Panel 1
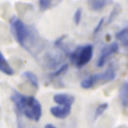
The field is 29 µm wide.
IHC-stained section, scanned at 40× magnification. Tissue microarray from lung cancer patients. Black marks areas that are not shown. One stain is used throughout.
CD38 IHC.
{"tissue": "alveoli"}
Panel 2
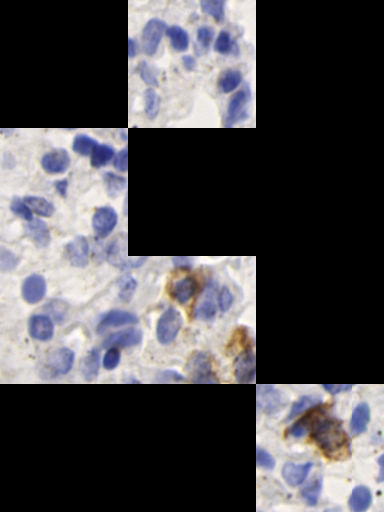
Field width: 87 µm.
{"tissue": "alveoli"}
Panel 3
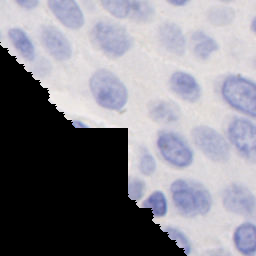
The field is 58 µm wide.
{"tissue": "tumor"}